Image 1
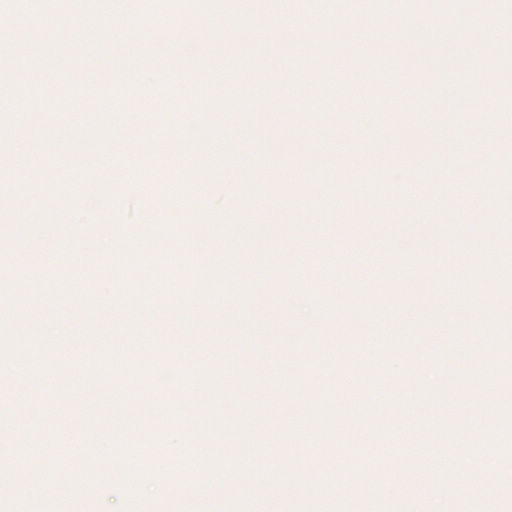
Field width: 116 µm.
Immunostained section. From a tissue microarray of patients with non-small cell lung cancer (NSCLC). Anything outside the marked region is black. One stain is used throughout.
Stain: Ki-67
Tissue: background
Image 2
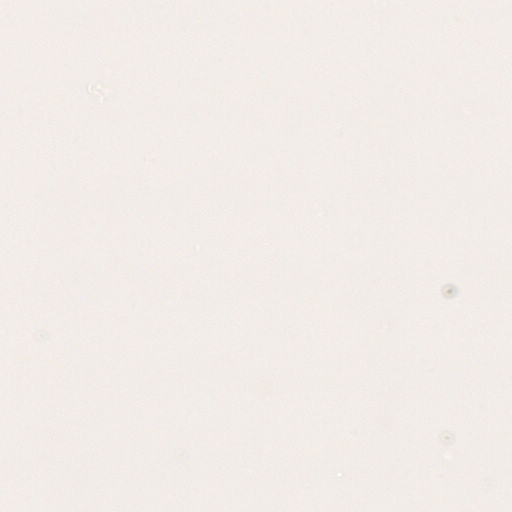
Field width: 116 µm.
Tissue: background
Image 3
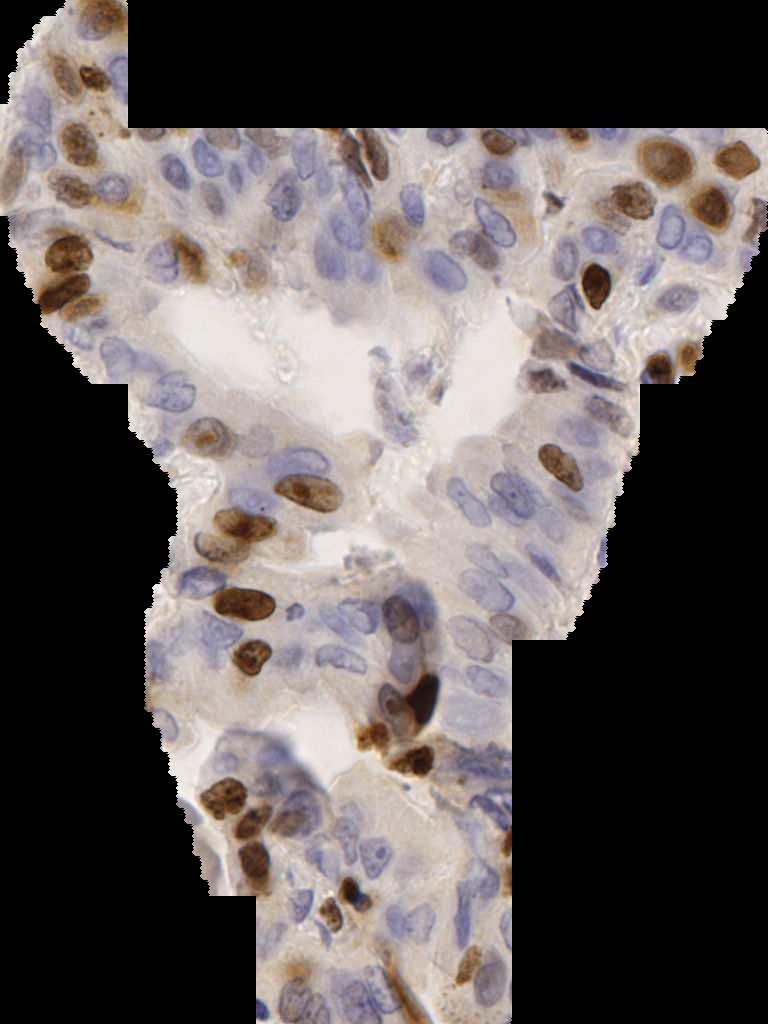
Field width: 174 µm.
Tissue: tumor